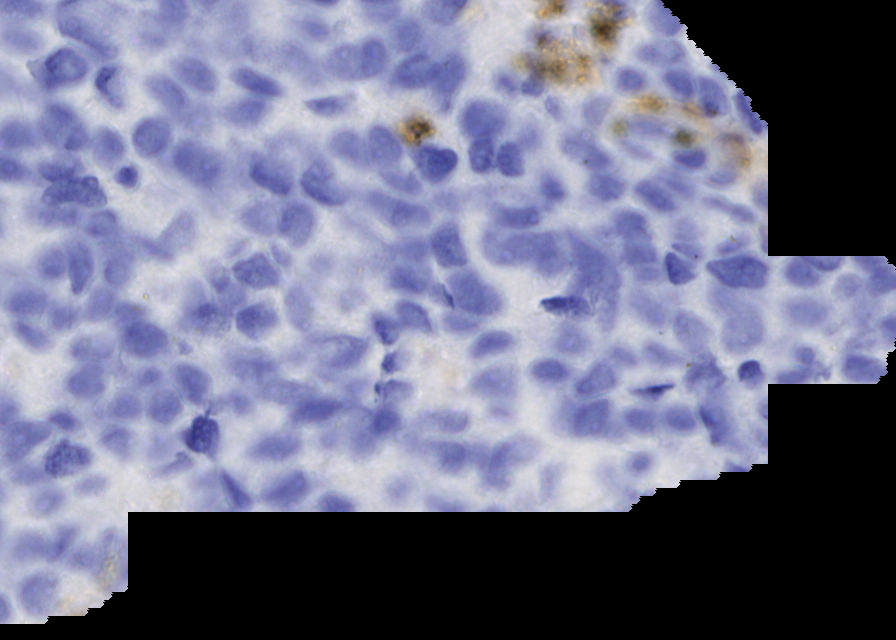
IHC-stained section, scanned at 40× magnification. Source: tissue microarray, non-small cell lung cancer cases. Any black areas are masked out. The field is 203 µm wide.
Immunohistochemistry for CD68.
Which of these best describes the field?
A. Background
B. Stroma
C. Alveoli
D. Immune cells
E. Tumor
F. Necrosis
E. Tumor